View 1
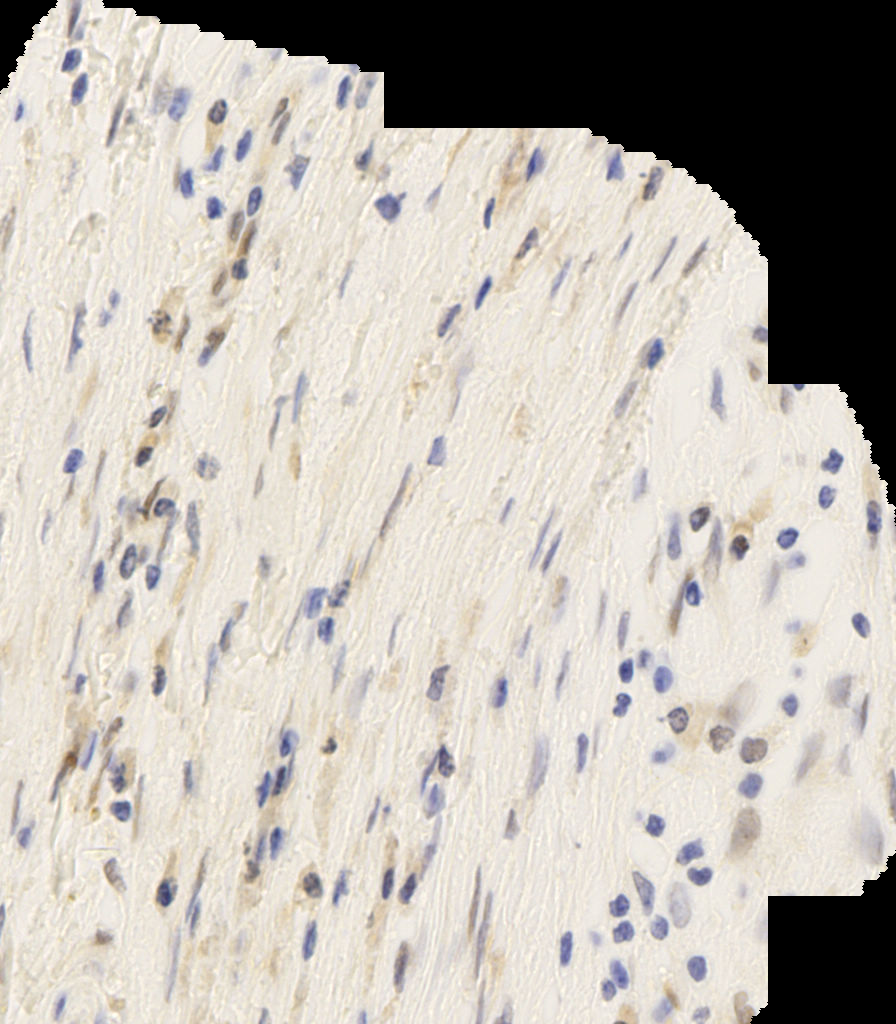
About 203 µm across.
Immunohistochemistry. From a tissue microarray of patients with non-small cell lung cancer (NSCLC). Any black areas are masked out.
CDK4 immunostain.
The region was marked as stroma.
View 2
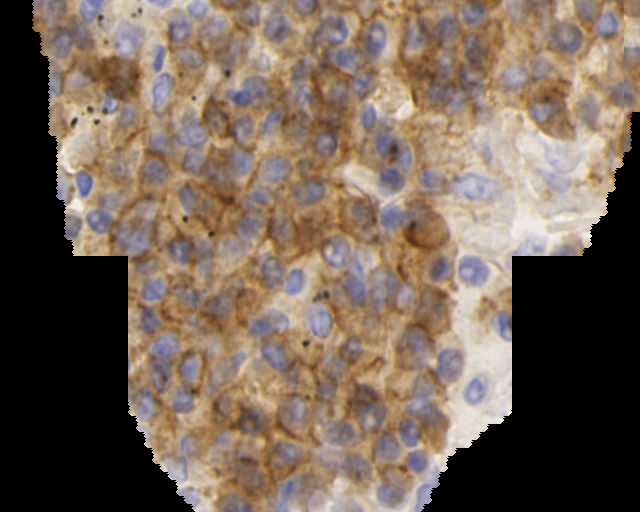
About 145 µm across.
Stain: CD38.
Tissue type: immune cells.